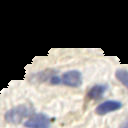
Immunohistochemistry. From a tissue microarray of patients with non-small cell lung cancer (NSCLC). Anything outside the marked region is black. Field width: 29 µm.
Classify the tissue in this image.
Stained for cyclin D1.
Alveoli.